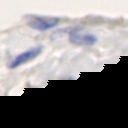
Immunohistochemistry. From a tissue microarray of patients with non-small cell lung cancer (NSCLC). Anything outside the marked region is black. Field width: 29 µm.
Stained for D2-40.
Predominantly alveolar tissue.